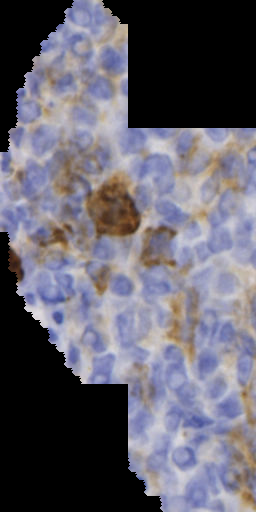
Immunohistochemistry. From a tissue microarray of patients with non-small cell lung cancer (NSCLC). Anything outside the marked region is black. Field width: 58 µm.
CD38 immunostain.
Predominantly immune cells.